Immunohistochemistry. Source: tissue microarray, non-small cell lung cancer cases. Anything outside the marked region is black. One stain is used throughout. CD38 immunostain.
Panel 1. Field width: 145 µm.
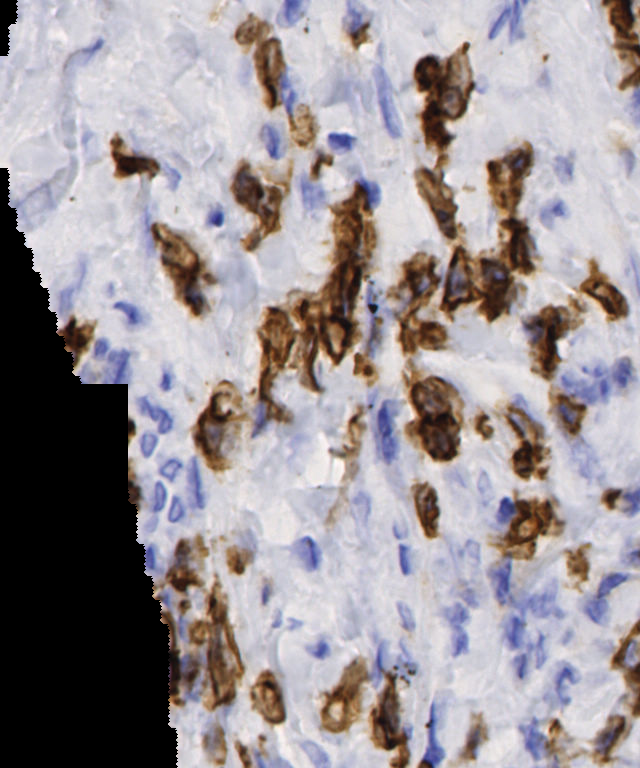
Stromal tissue.
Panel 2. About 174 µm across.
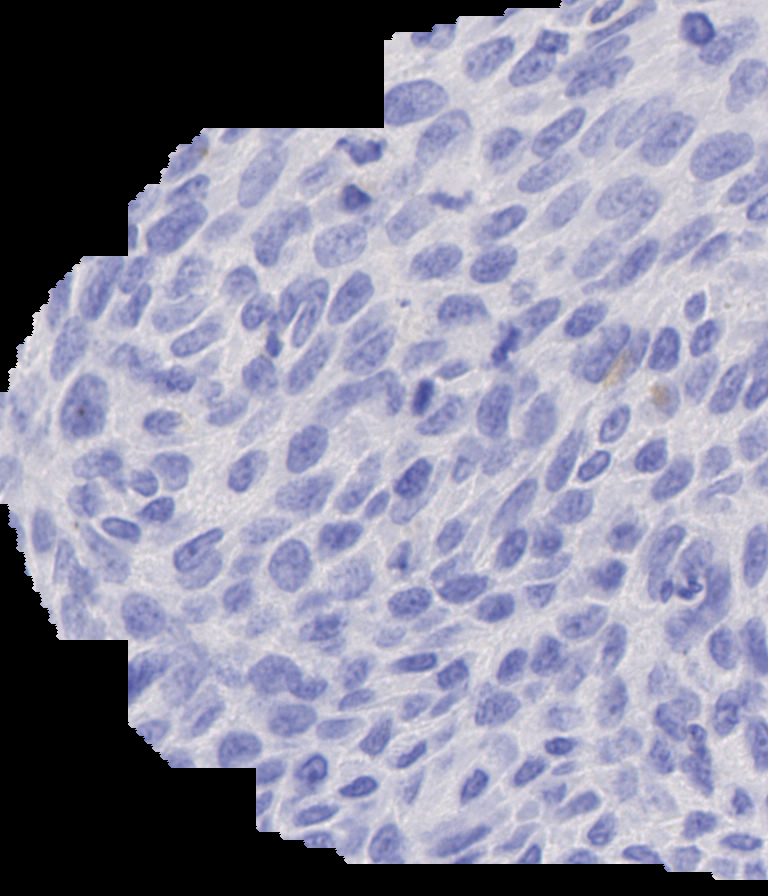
Tissue type: tumor cells.
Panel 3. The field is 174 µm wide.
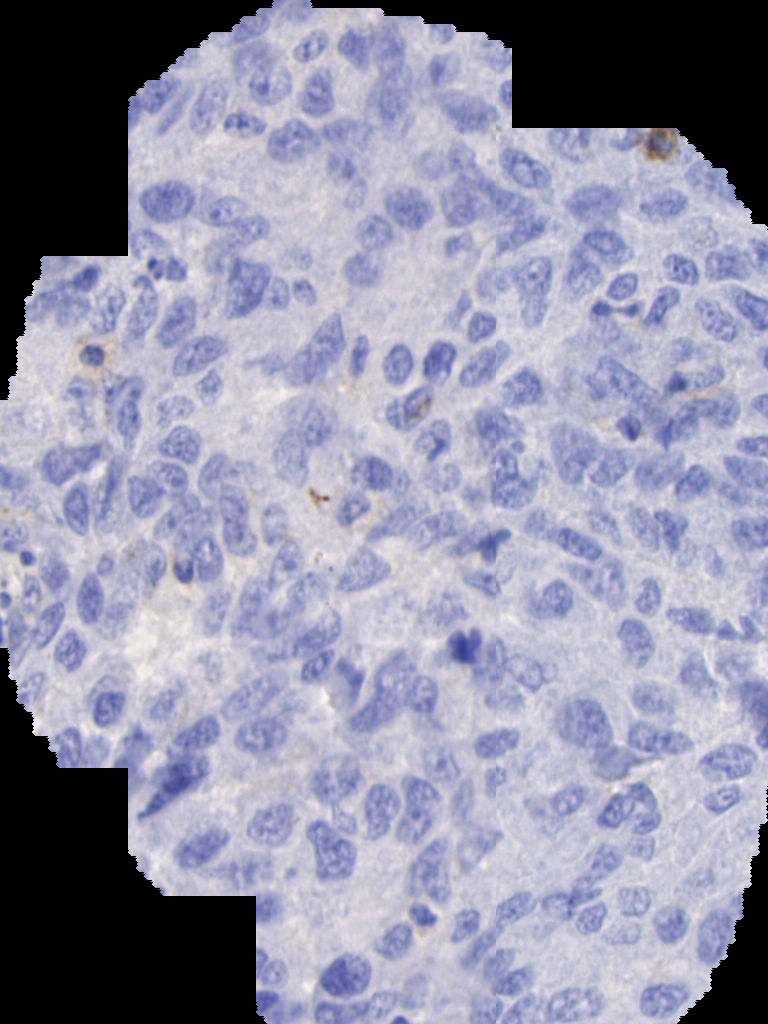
The field consists mainly of tumor cells.